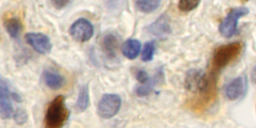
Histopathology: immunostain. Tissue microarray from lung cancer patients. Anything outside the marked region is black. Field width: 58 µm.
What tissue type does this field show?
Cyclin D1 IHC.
Alveoli.